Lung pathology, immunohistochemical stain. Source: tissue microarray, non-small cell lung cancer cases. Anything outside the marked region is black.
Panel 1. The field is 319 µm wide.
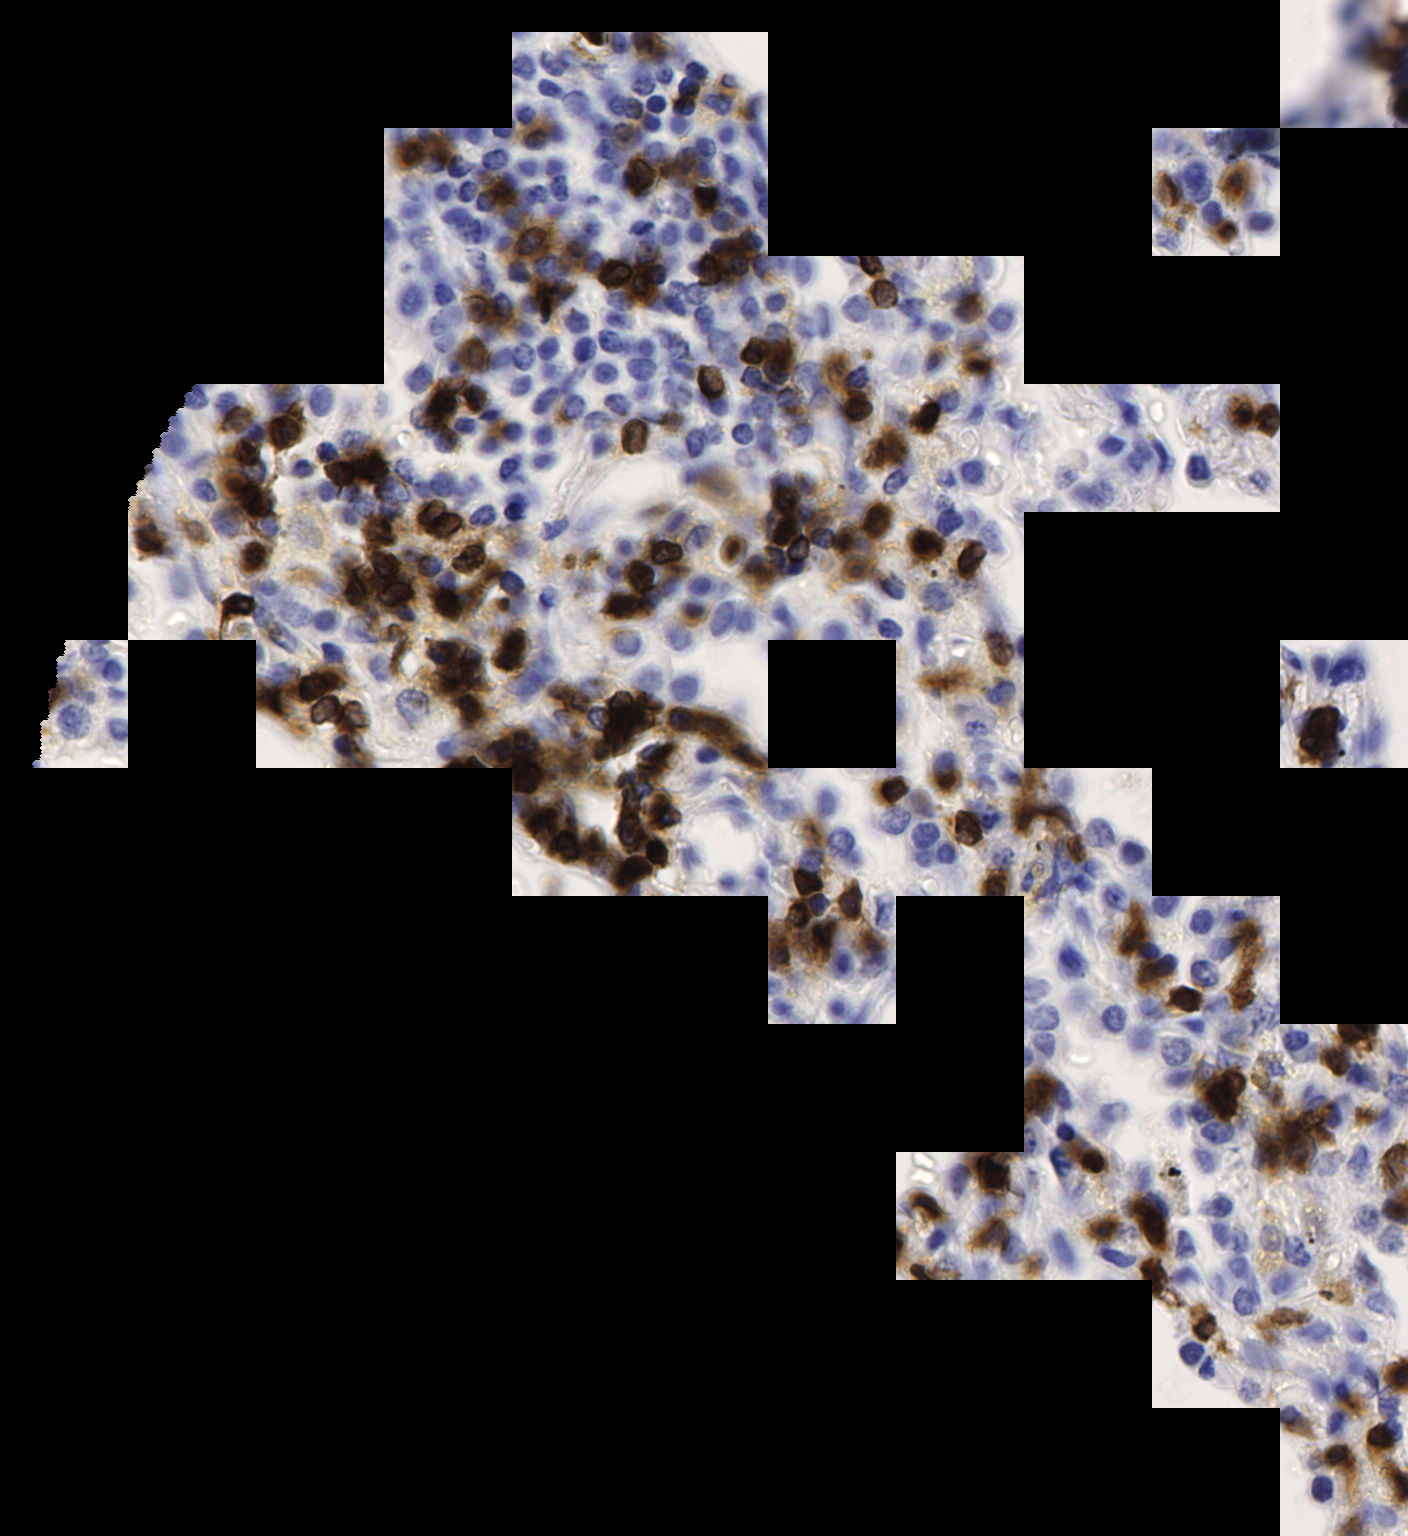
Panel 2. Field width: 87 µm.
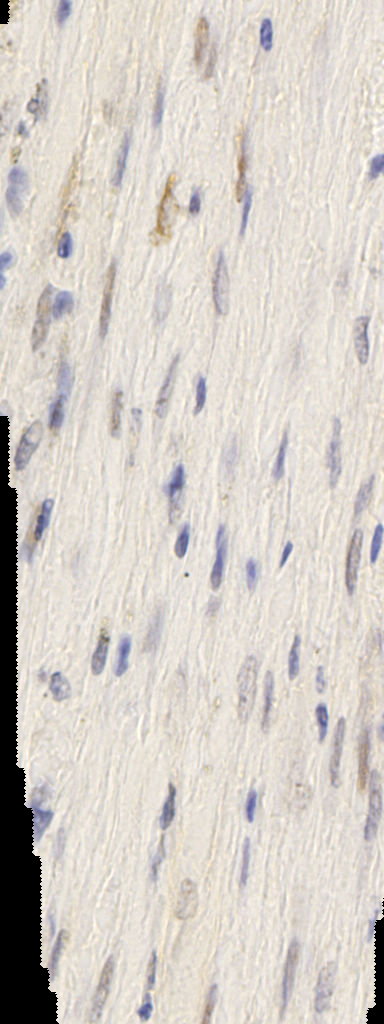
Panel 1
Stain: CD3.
The field consists mainly of alveolar tissue.
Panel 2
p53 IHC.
Stromal tissue.